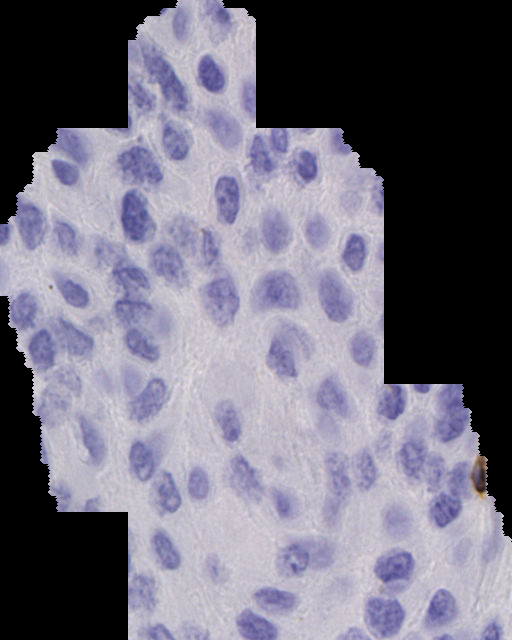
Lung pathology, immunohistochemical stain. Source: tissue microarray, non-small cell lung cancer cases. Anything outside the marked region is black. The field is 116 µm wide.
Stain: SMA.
Tissue type: tumor.